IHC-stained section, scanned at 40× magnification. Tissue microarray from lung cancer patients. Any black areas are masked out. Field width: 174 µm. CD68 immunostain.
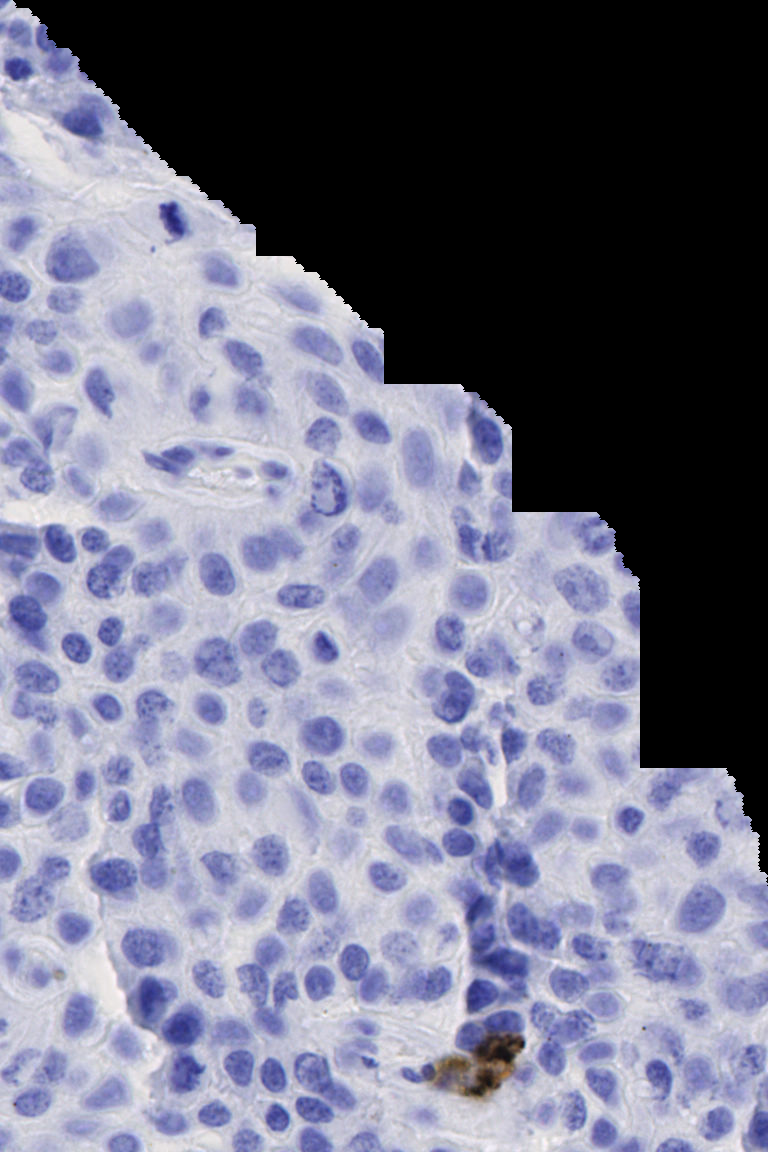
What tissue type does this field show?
Tumor cells.